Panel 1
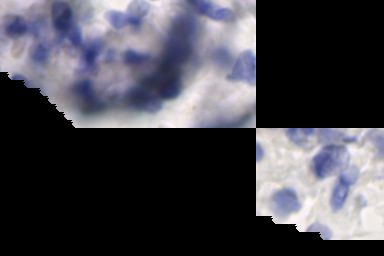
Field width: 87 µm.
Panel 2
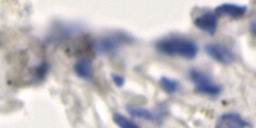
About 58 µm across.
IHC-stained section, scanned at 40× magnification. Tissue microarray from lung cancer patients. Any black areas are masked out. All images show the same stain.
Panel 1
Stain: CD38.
This field shows alveolar tissue.
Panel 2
The field consists mainly of alveolar tissue.